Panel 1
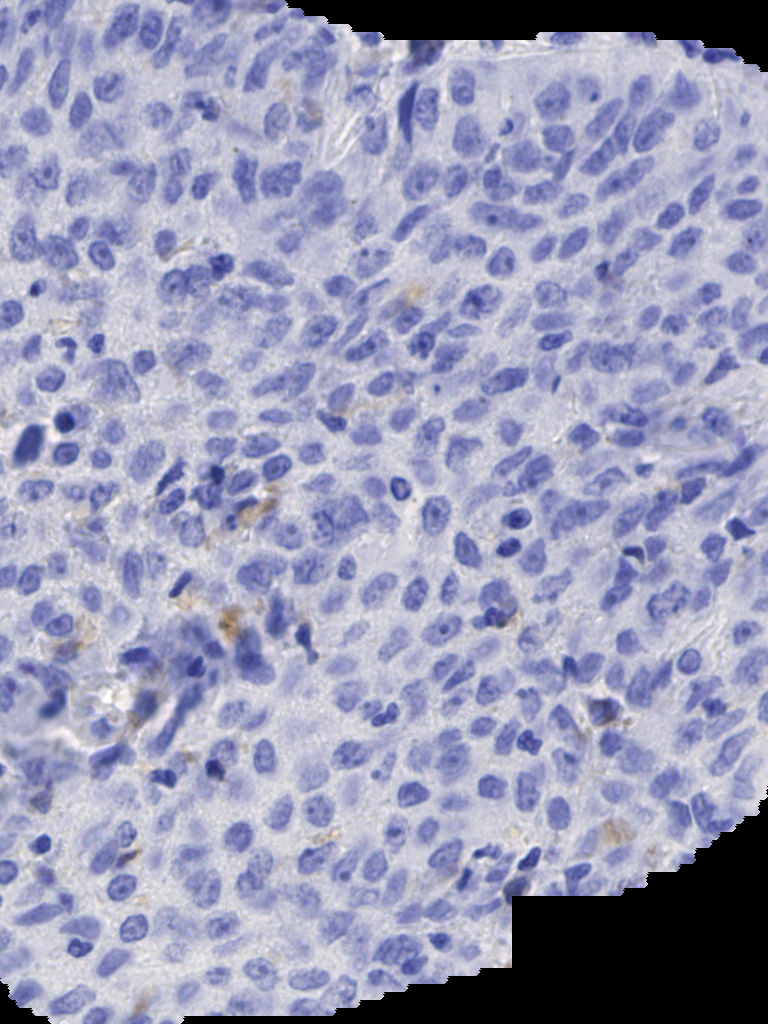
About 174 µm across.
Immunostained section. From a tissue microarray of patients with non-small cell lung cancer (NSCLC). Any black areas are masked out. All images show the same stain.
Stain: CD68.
{"tissue": "tumor"}
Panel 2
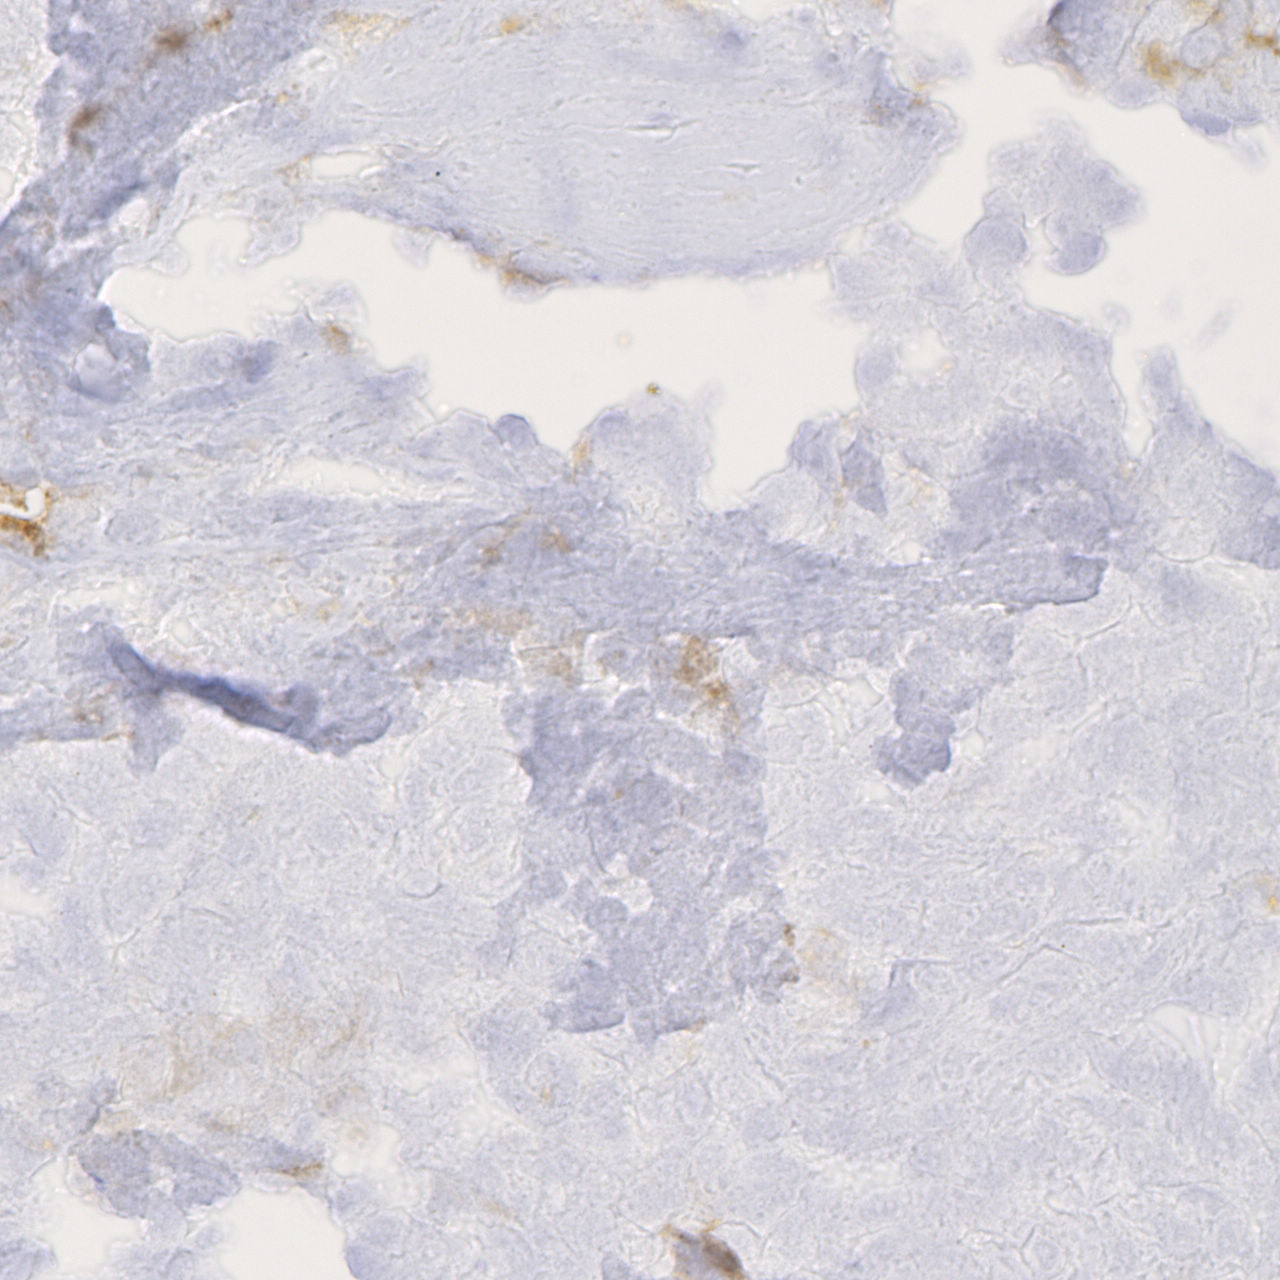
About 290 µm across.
{"tissue": "necrosis"}
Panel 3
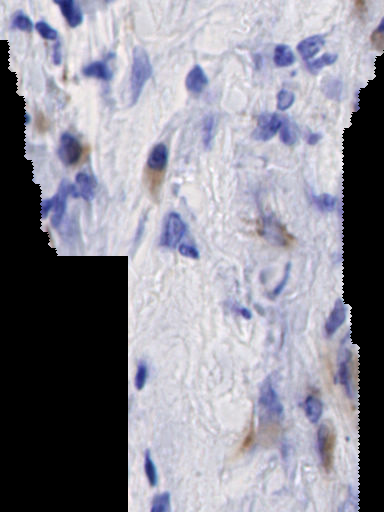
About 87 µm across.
{"tissue": "stroma"}